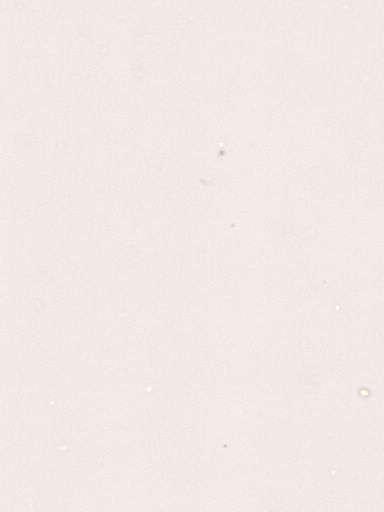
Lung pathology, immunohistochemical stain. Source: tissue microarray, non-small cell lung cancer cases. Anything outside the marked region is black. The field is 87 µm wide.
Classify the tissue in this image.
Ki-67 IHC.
Background.